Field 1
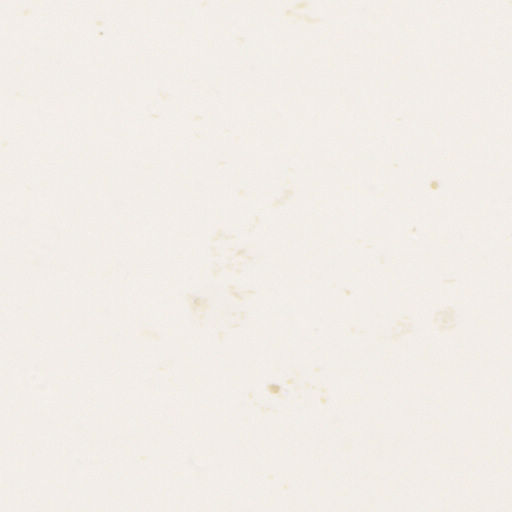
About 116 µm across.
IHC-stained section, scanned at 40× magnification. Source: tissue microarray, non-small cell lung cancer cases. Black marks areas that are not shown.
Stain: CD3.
{"tissue": "background"}
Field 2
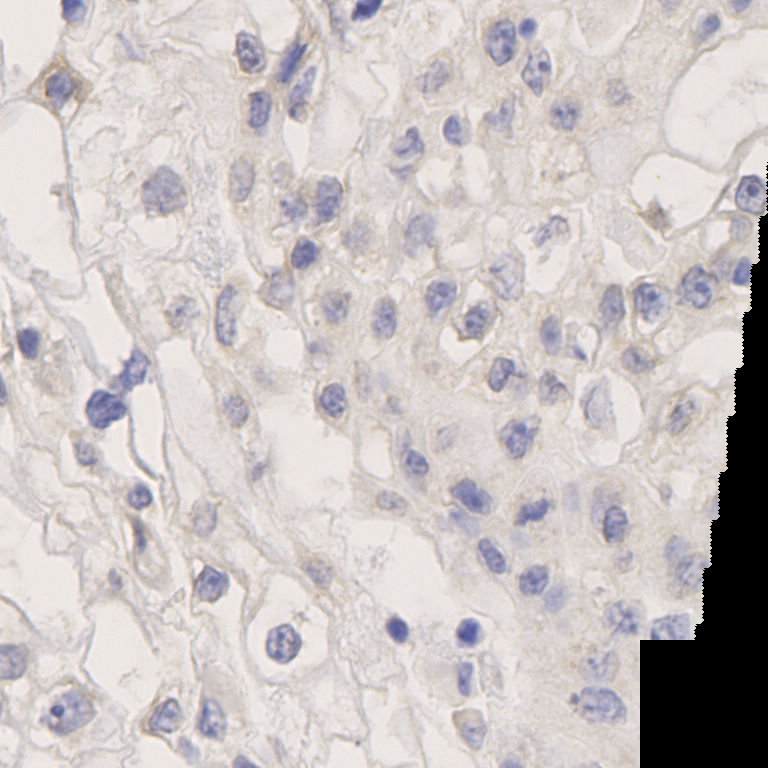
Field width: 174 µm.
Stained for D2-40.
{"tissue": "tumor"}
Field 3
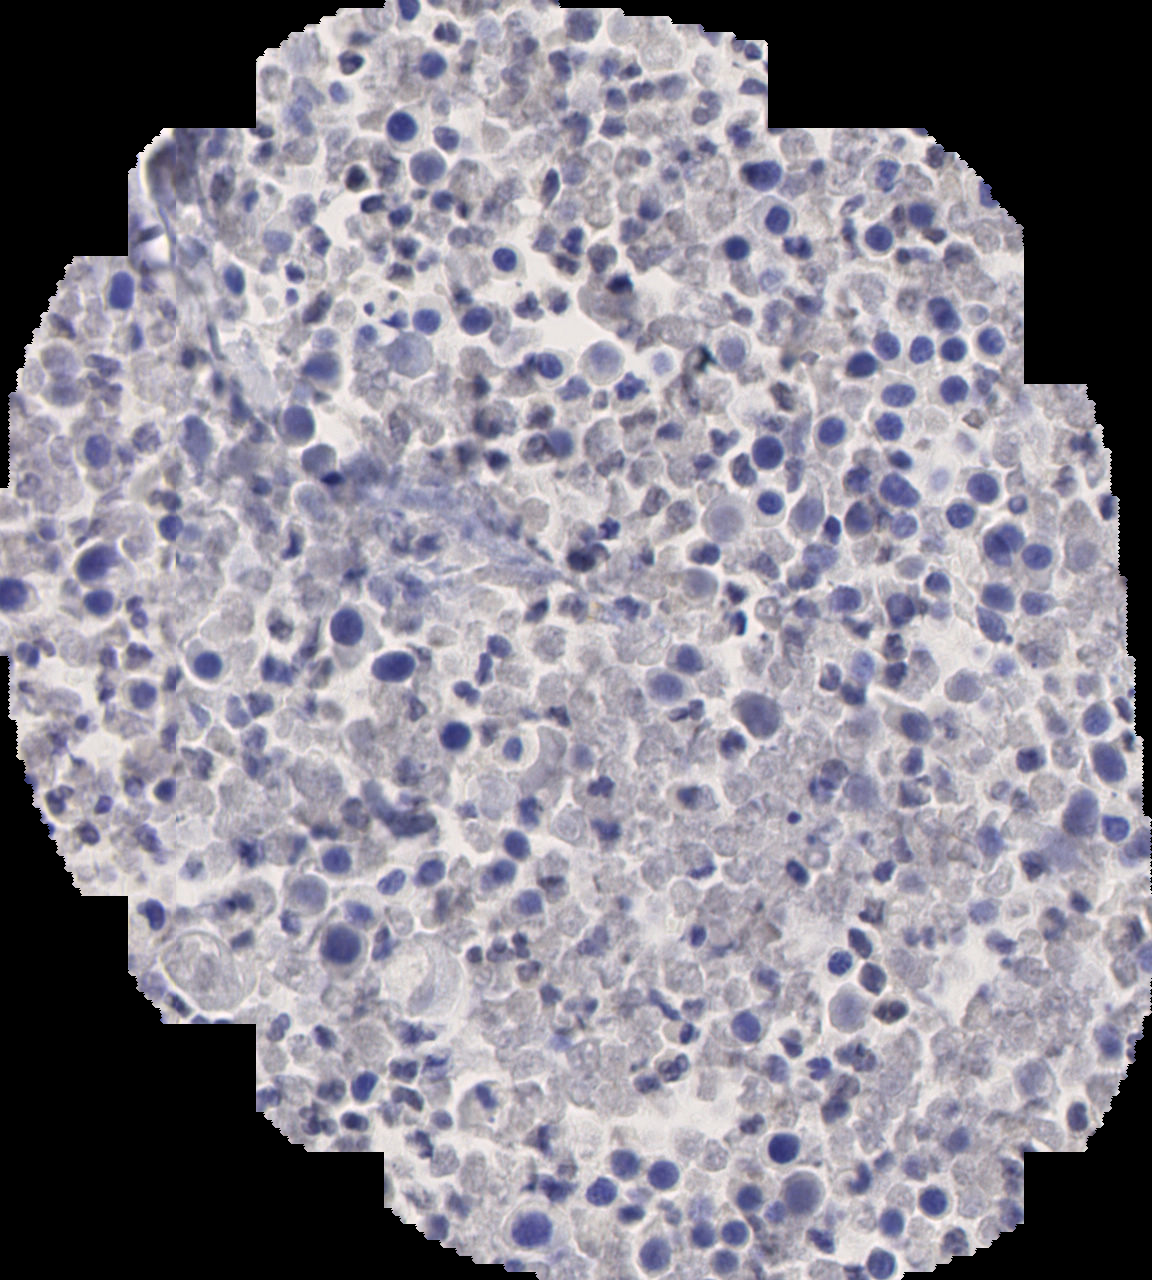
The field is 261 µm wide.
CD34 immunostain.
{"tissue": "necrosis"}
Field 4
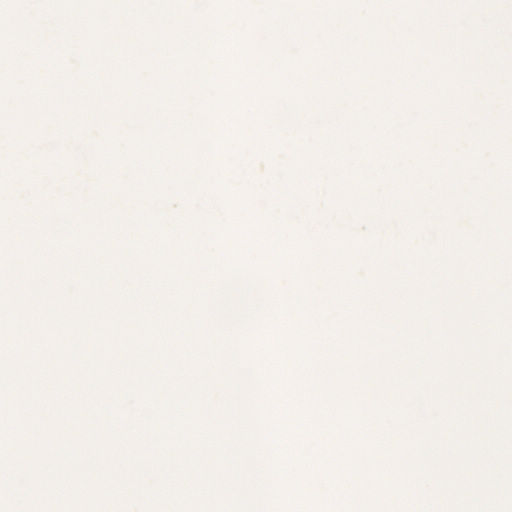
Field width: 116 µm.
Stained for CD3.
{"tissue": "background"}